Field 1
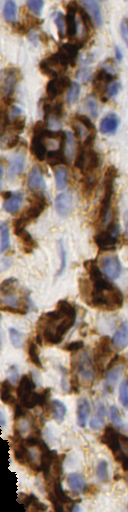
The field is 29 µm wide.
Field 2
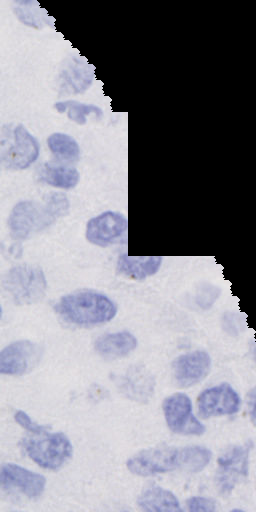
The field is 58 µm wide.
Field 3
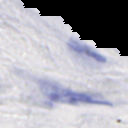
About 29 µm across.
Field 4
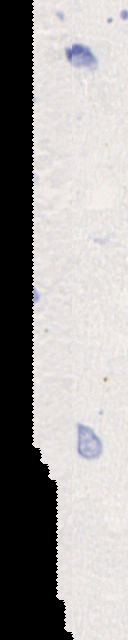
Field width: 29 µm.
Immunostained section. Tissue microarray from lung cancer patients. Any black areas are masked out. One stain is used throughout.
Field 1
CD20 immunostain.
{"tissue": "immune cells"}
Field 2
{"tissue": "tumor"}
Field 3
{"tissue": "stroma"}
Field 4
{"tissue": "necrosis"}